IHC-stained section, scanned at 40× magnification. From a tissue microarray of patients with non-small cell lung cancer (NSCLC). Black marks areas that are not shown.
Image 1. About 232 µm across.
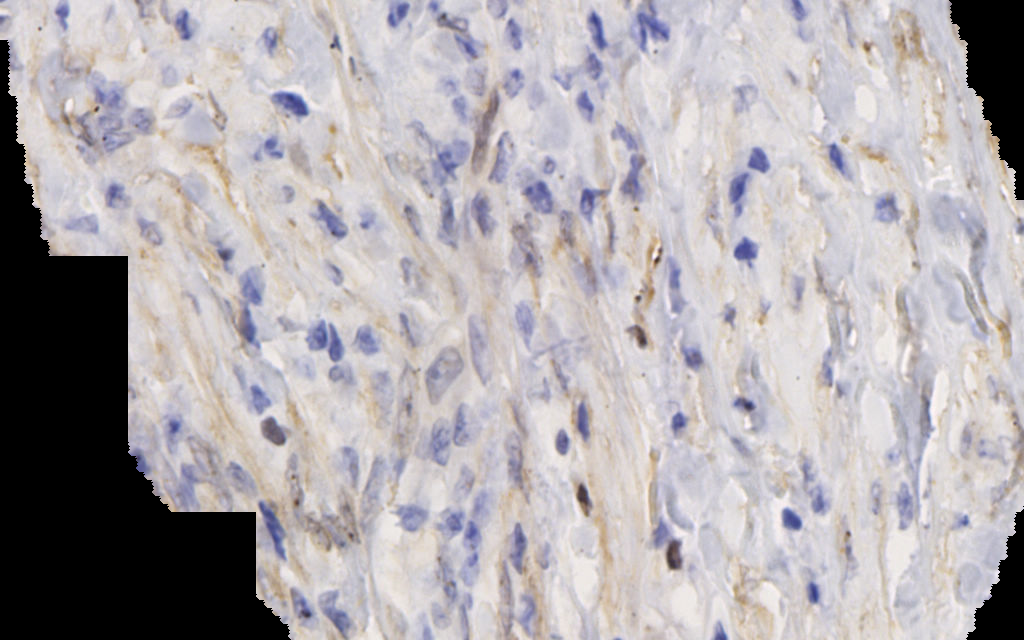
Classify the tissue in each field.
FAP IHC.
Stromal tissue.
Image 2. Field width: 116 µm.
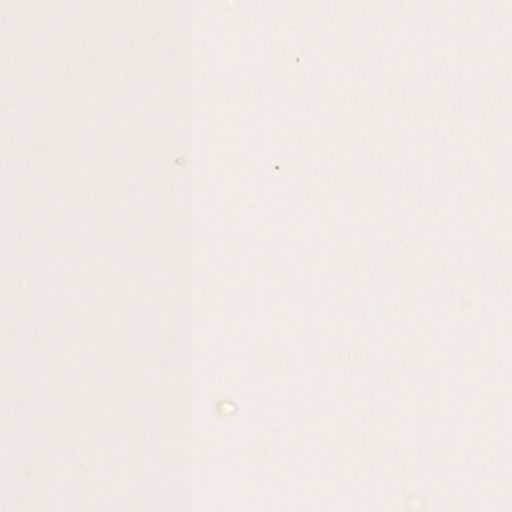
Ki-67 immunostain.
Background.
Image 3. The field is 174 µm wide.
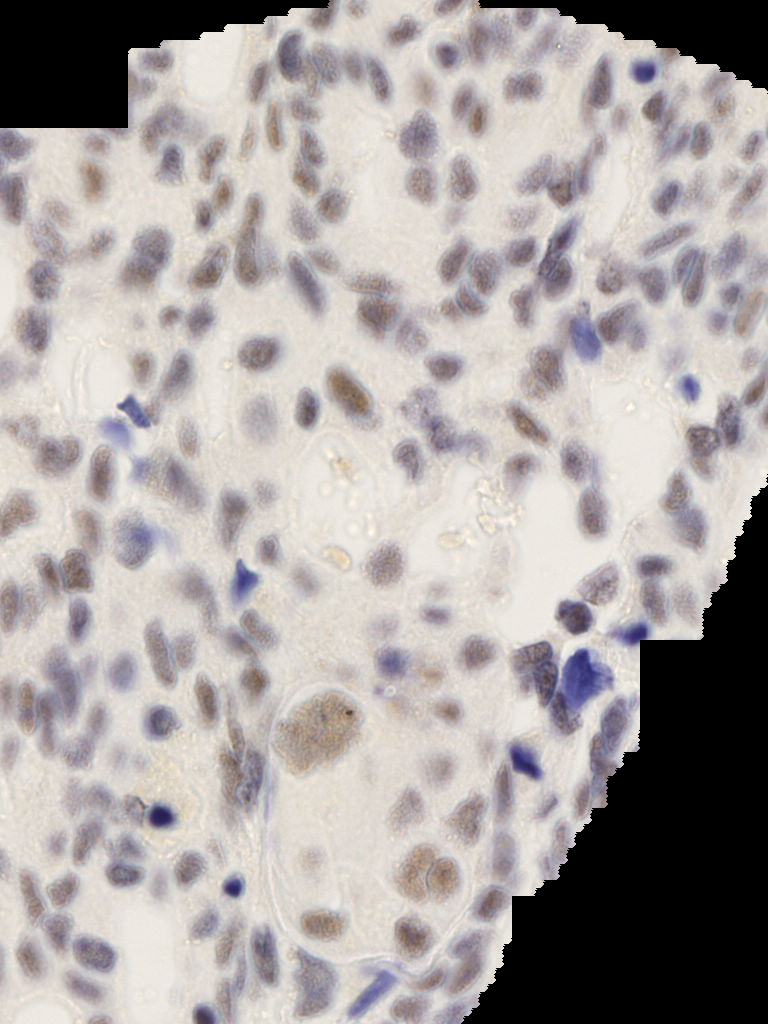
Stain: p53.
Tumor cells.
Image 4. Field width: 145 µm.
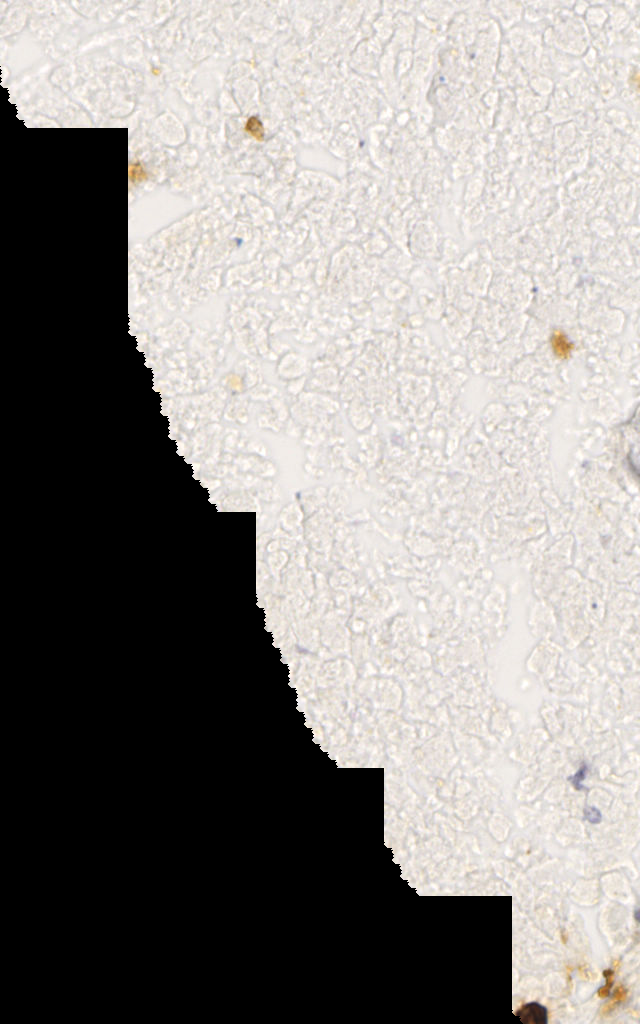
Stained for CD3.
Necrotic tissue.